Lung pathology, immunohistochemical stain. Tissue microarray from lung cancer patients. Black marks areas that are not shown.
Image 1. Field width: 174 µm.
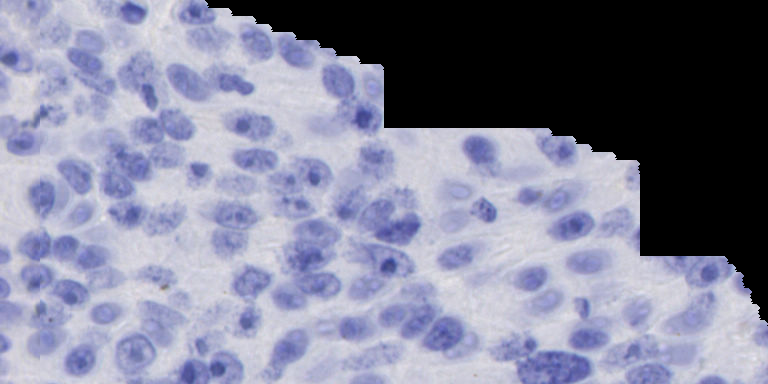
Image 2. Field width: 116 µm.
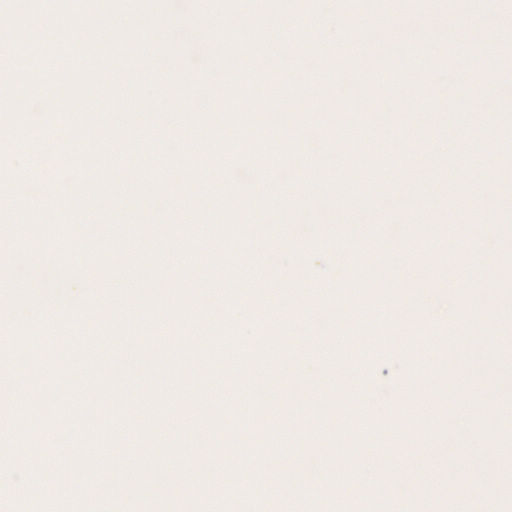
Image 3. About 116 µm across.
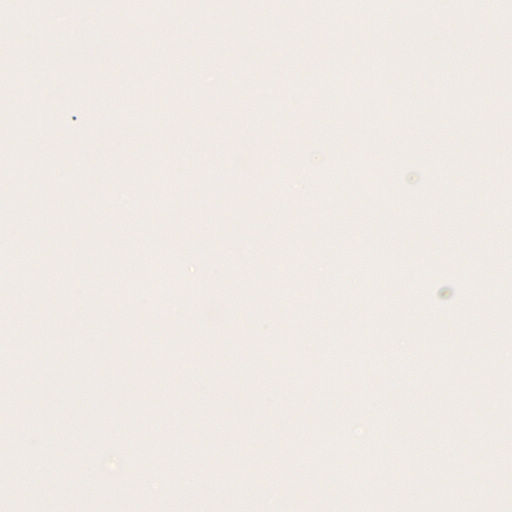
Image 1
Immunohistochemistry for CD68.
Predominantly tumor tissue.
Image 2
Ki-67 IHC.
Tissue type: background.
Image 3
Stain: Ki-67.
Labeled "background".